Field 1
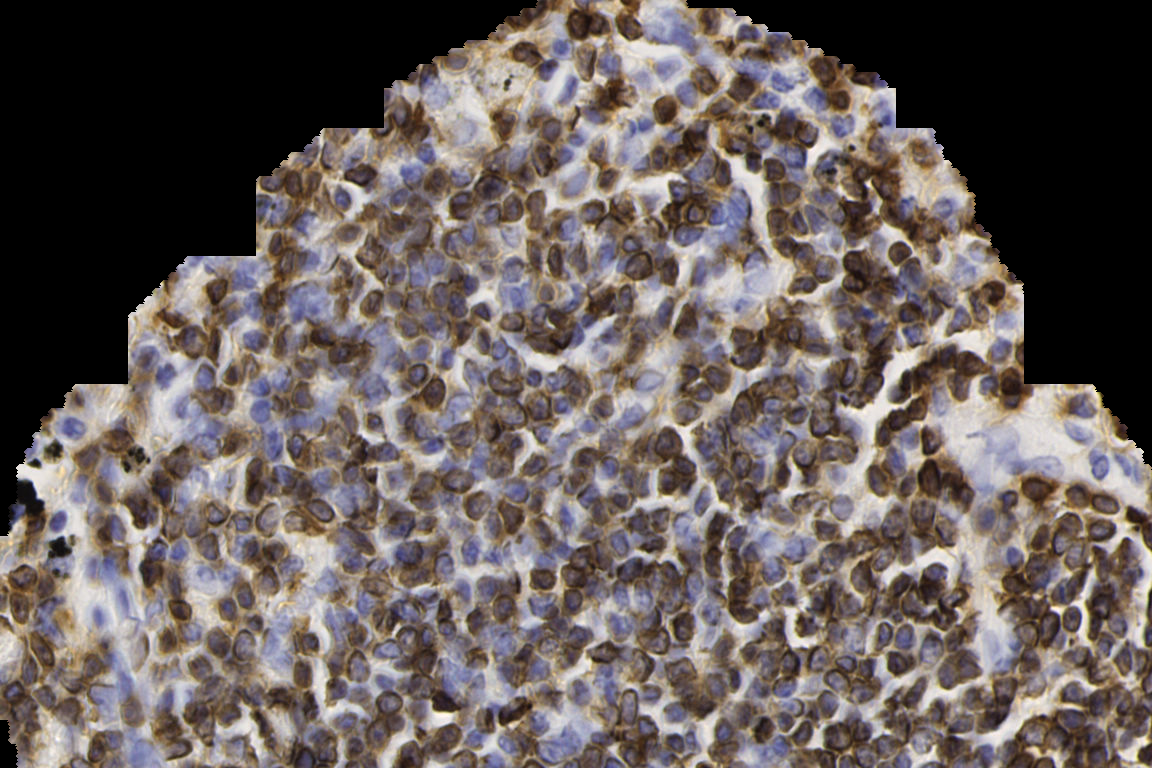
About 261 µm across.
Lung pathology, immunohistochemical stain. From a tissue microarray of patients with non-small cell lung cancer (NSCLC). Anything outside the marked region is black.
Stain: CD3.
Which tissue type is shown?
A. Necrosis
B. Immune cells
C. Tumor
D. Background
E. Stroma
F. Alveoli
B. Immune cells
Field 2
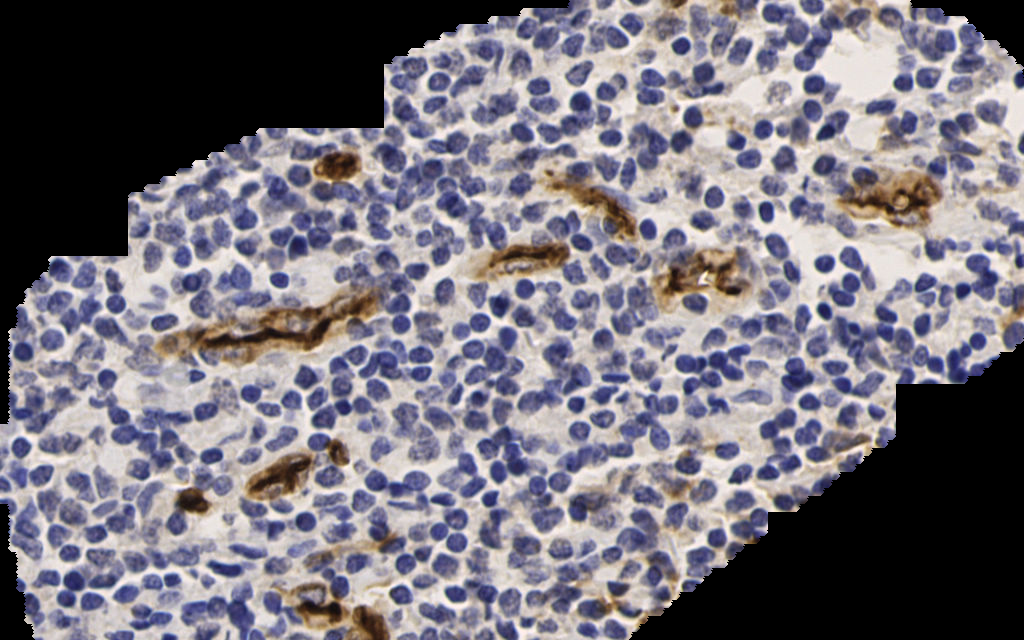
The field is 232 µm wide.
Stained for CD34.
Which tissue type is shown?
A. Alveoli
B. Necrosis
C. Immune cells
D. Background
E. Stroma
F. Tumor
C. Immune cells